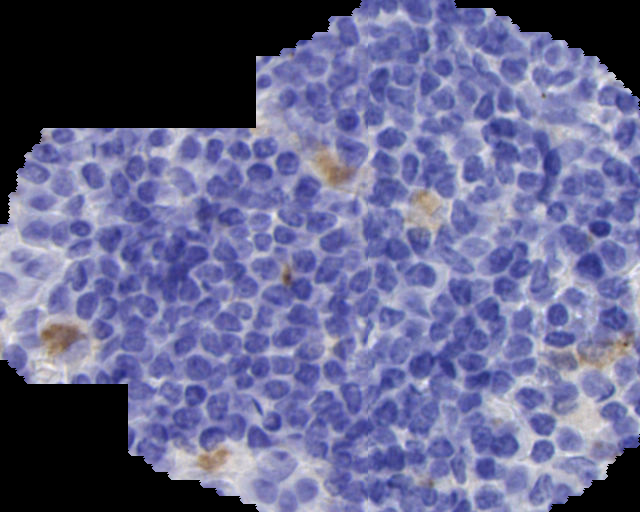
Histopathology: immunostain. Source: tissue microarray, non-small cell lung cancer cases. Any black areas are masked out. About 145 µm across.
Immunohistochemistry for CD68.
Tissue type: immune cells.